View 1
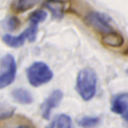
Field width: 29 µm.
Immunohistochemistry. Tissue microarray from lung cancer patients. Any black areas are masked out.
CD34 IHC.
Predominantly alveoli.
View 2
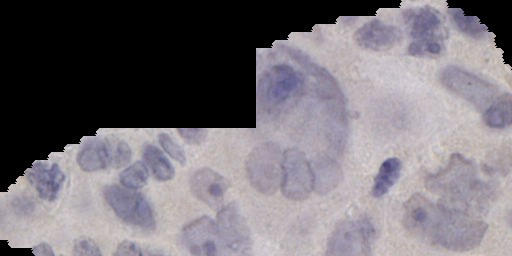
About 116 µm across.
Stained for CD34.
Predominantly tumor cells.
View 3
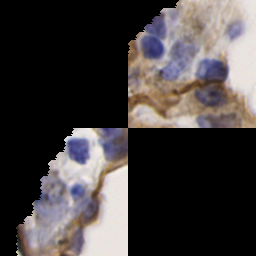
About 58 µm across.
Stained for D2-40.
This field shows alveoli.